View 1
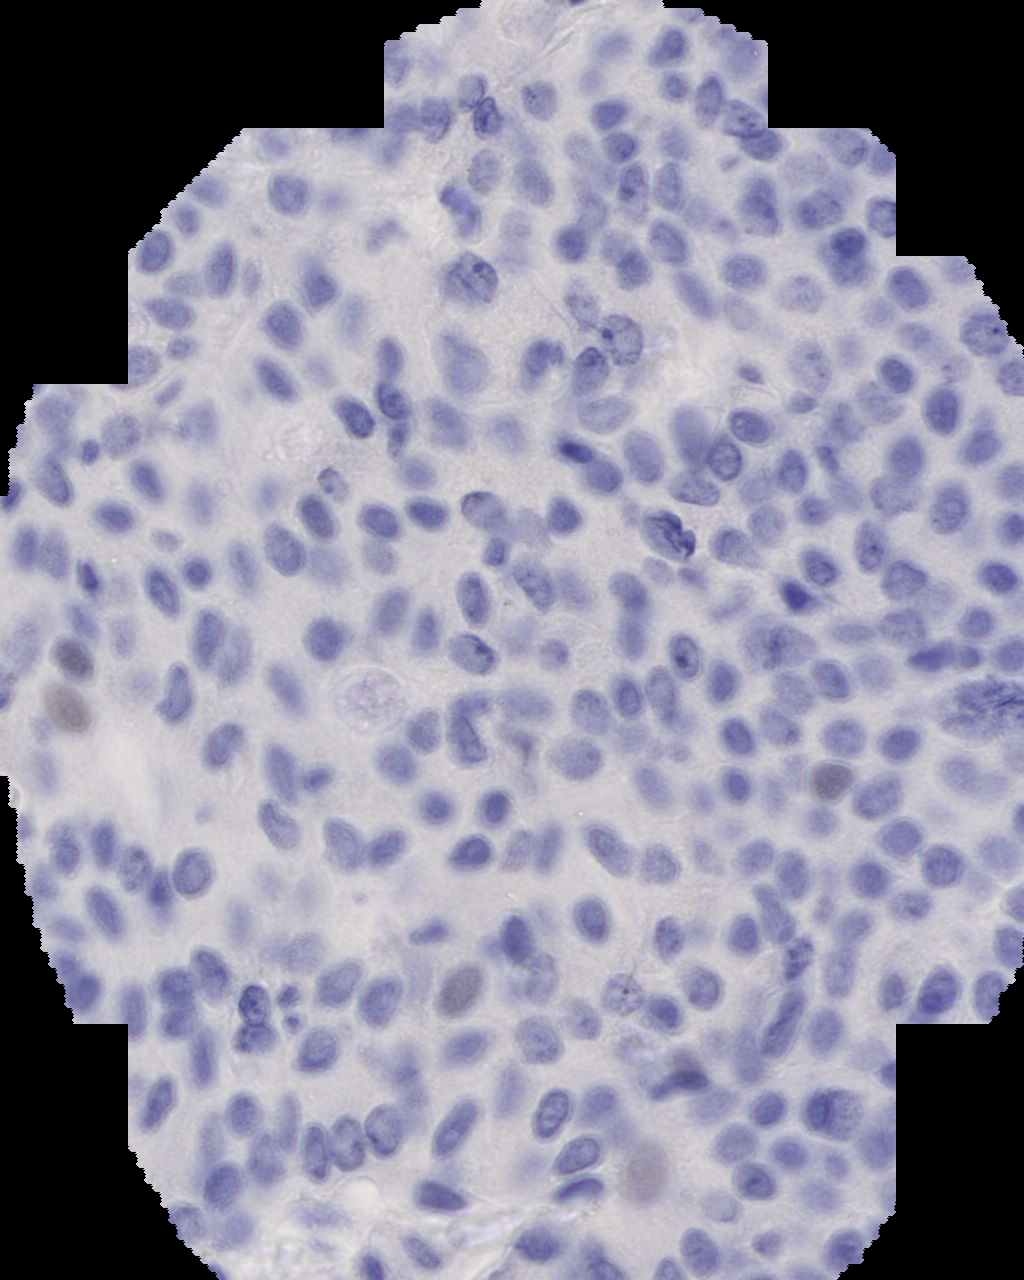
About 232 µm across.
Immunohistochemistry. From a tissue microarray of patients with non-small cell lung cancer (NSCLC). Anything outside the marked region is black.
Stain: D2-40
Tissue: tumor
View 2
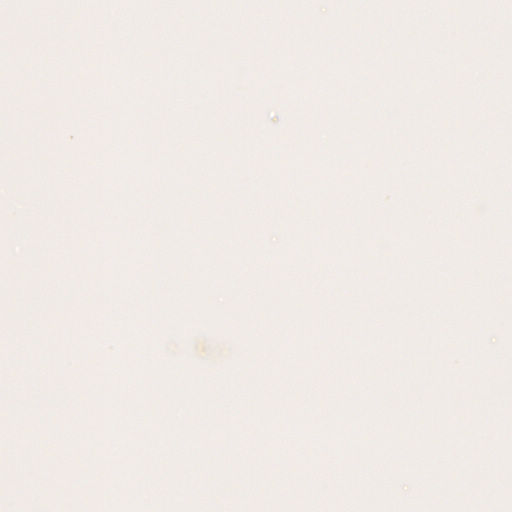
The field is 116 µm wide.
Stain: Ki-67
Tissue: background
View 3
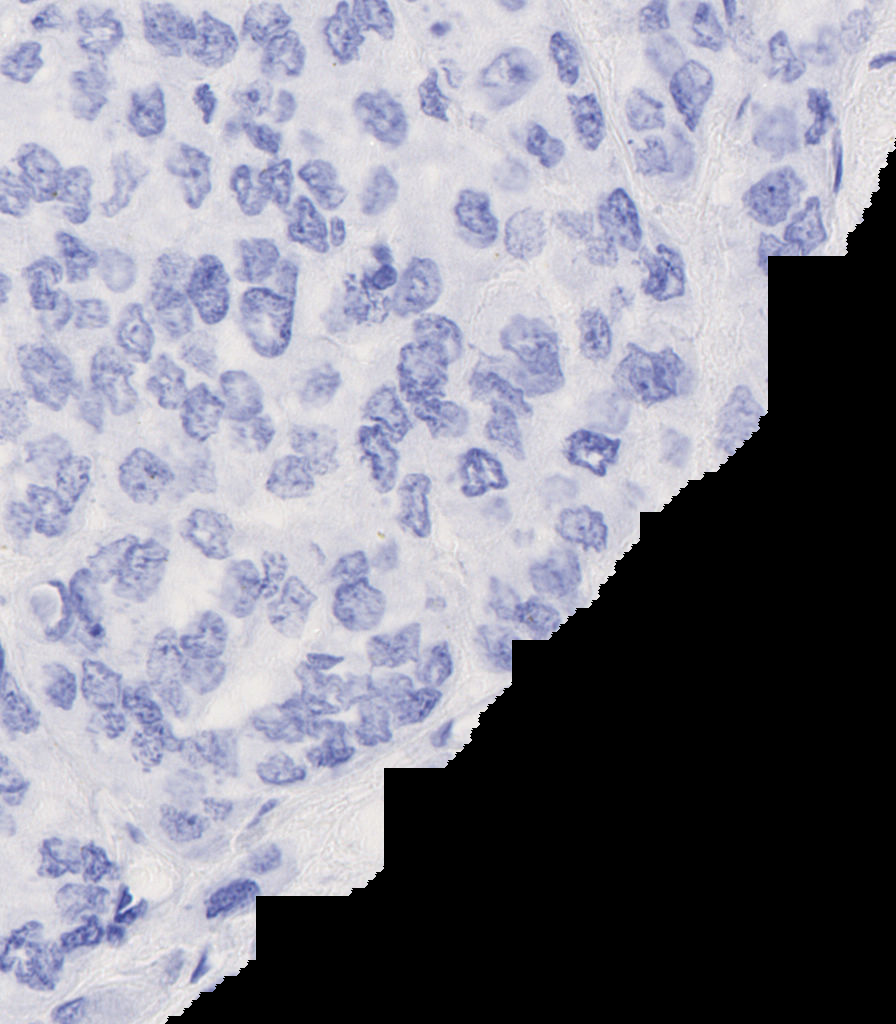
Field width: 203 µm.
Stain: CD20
Tissue: tumor